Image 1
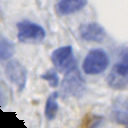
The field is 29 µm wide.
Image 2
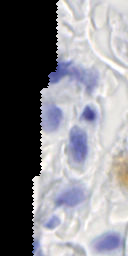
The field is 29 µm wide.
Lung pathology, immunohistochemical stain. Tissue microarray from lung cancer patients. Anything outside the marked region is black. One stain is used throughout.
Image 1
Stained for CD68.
Predominantly alveolar tissue.
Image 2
The region was marked as alveolar tissue.